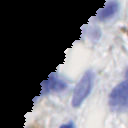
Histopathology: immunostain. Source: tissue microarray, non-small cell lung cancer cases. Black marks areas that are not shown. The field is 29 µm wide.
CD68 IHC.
{"tissue": "alveoli"}